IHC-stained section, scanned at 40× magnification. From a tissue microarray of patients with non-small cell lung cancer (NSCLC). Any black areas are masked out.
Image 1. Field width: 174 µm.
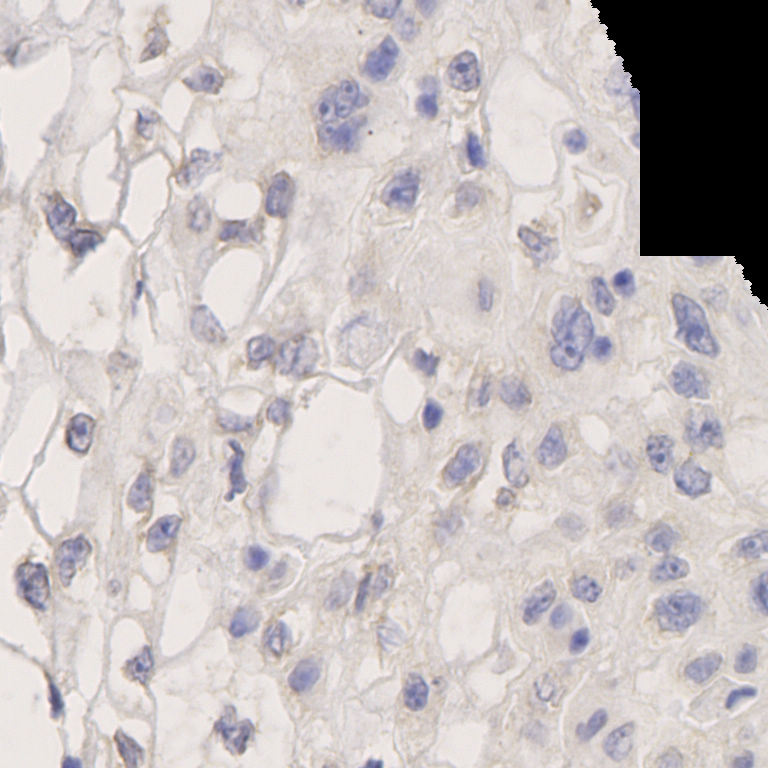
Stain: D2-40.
The region was marked as tumor.
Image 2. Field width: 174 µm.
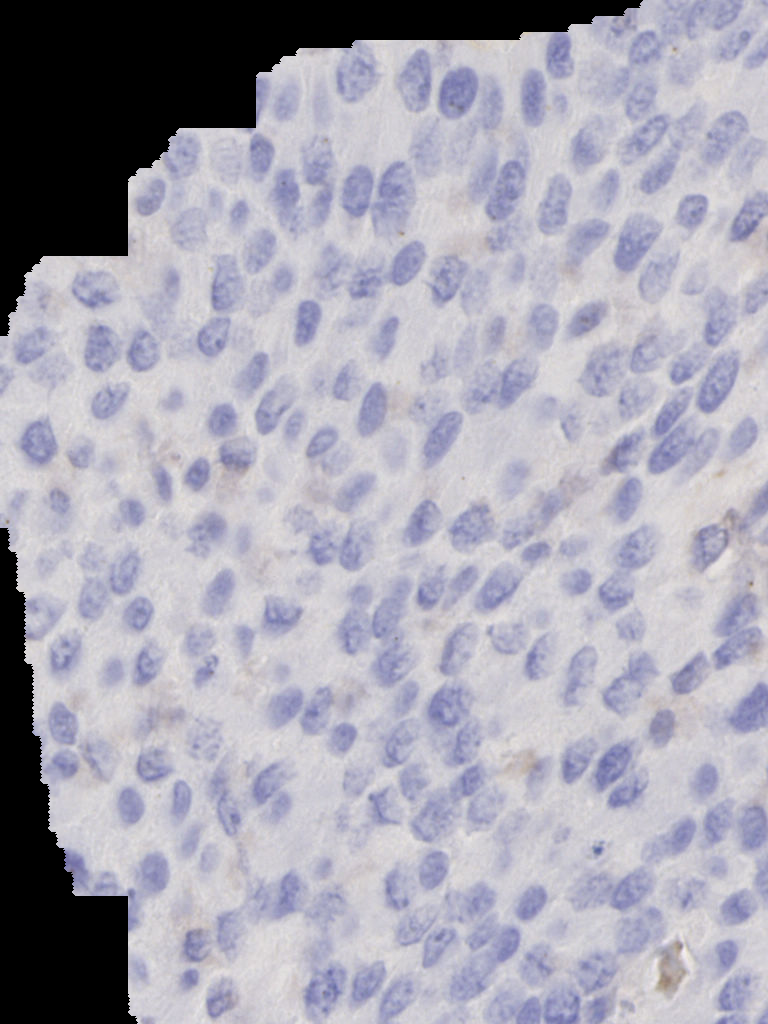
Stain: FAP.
This field shows tumor.